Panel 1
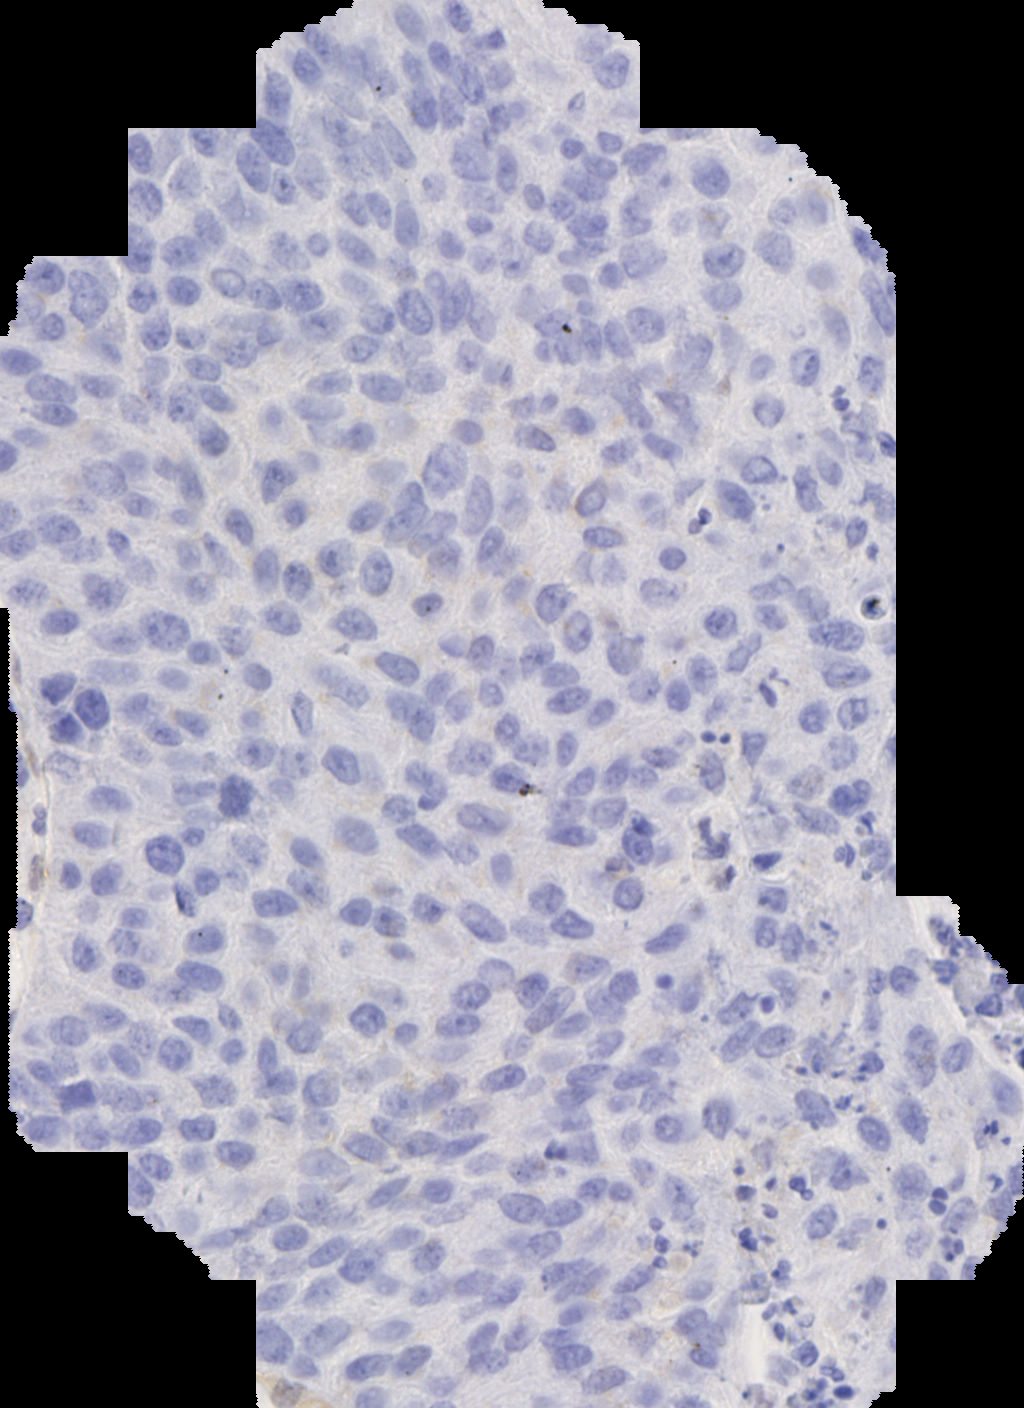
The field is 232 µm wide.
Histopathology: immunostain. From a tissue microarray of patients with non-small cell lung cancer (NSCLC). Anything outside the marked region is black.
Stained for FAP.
Predominantly tumor.
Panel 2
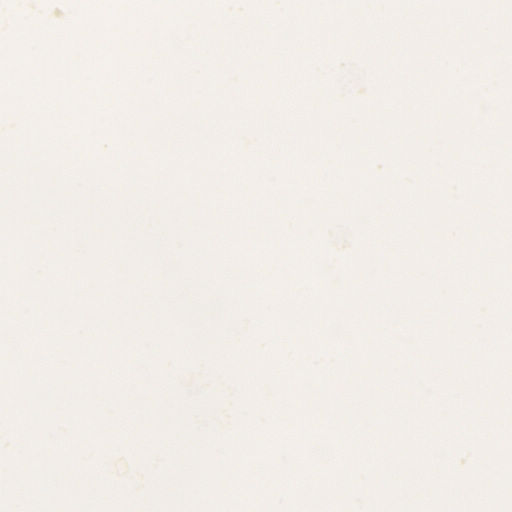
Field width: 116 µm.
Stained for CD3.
Background.